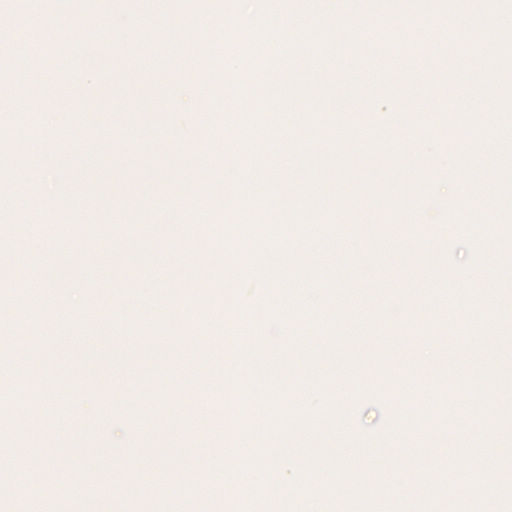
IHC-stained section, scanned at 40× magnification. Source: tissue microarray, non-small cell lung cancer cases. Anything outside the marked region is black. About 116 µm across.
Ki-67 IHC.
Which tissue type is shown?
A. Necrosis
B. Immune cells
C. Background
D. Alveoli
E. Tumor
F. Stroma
C. Background